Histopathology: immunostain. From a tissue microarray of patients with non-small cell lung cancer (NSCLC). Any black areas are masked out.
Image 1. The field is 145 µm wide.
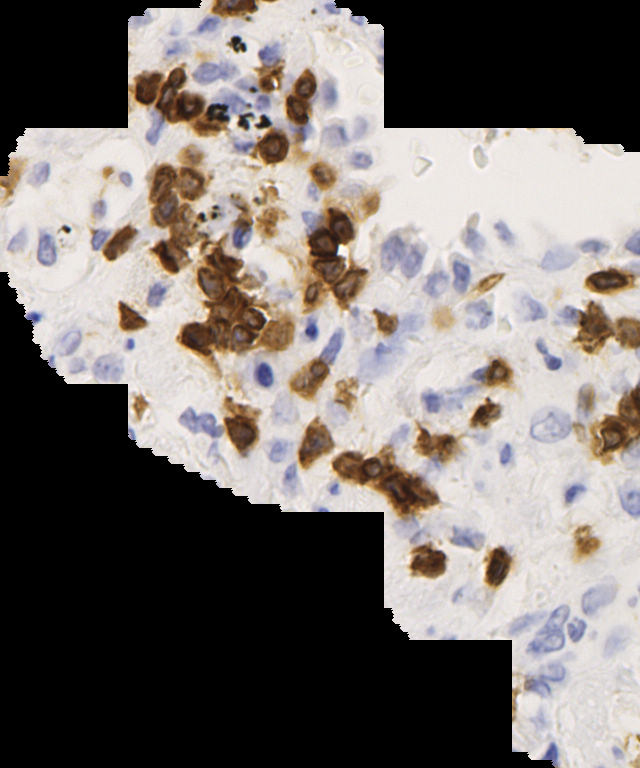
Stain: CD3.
The region was marked as immune cells.
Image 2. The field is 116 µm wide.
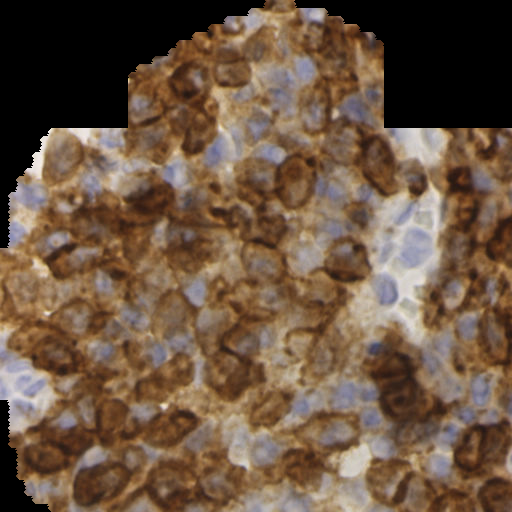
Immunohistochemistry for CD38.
The field consists mainly of immune cells.
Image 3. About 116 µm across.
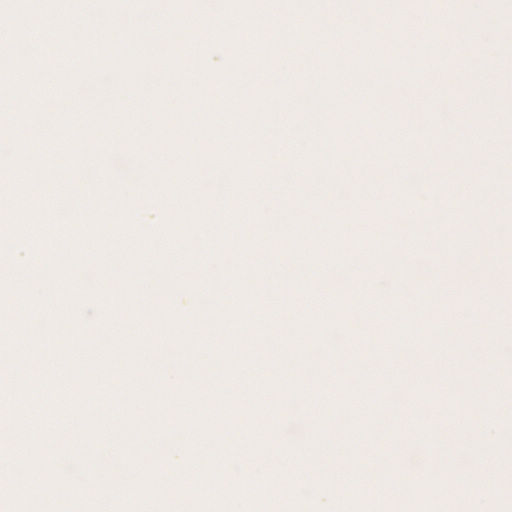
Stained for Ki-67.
Background.